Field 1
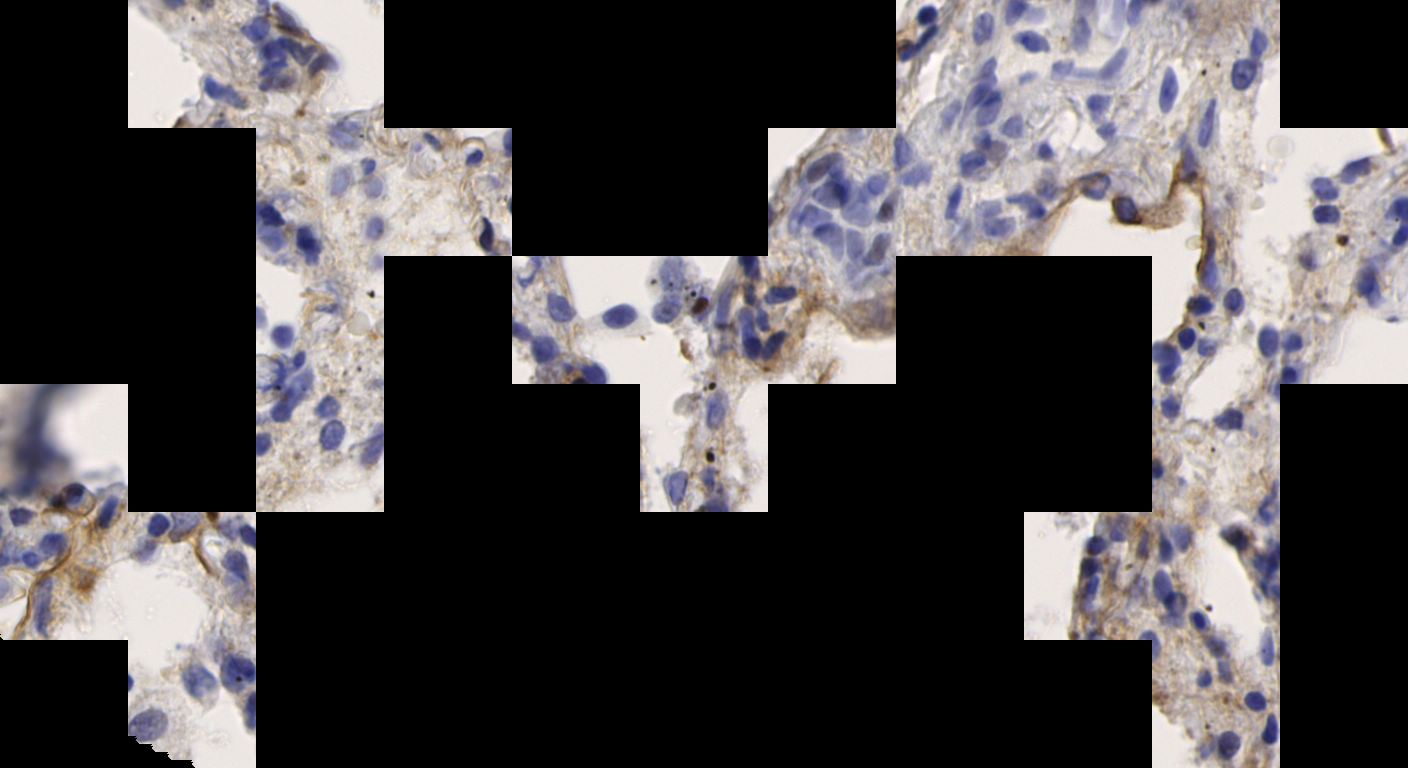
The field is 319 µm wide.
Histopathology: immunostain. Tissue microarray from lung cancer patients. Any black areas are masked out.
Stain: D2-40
Tissue: alveoli
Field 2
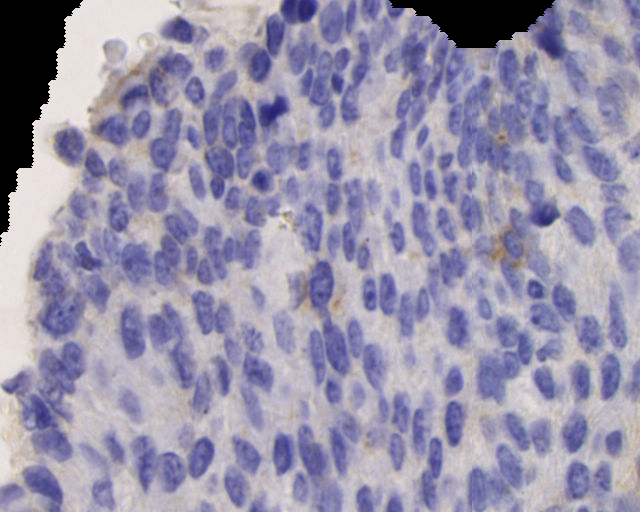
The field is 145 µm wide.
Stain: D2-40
Tissue: tumor